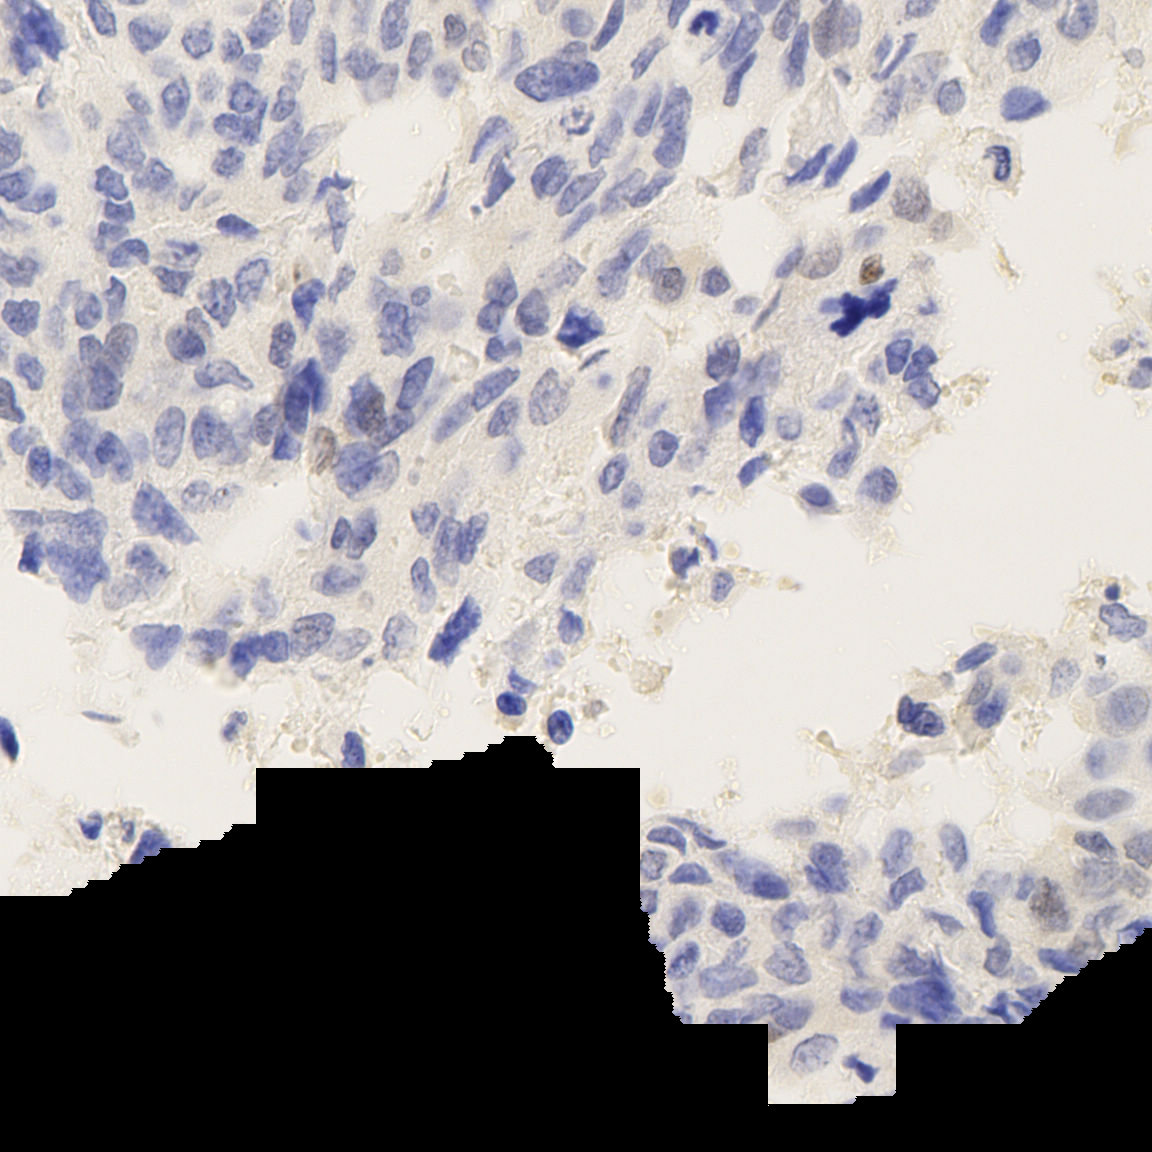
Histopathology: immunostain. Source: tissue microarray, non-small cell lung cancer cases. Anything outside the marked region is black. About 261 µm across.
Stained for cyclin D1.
Predominantly tumor cells.